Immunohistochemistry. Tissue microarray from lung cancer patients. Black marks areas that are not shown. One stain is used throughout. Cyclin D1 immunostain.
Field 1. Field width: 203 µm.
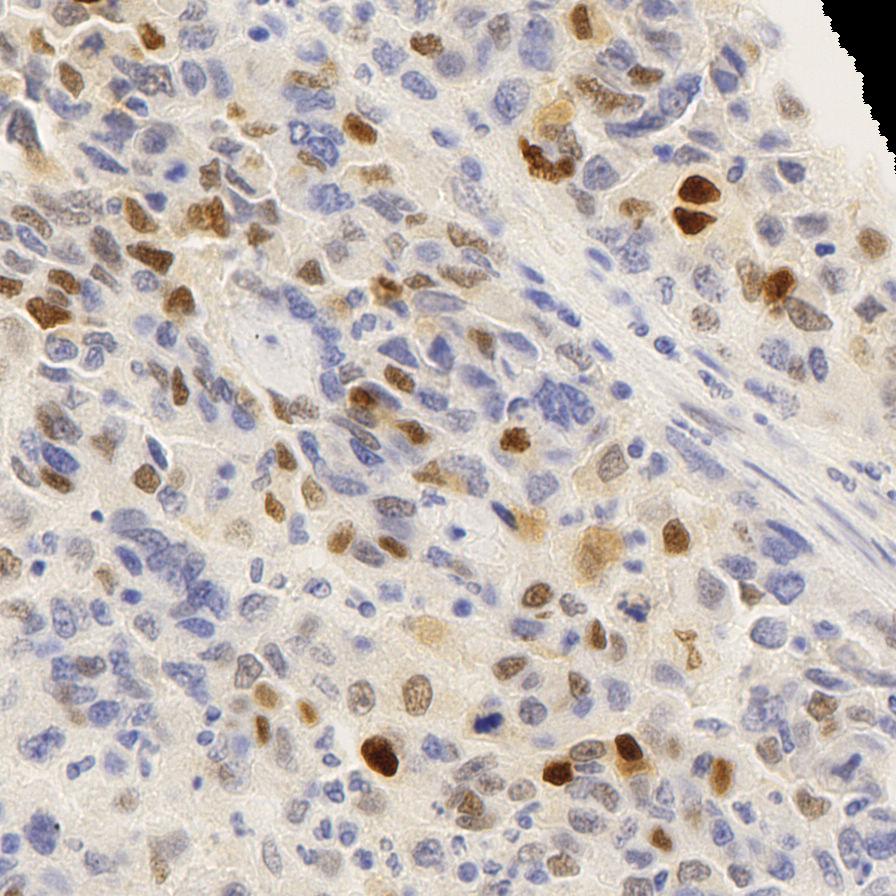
Tissue: tumor
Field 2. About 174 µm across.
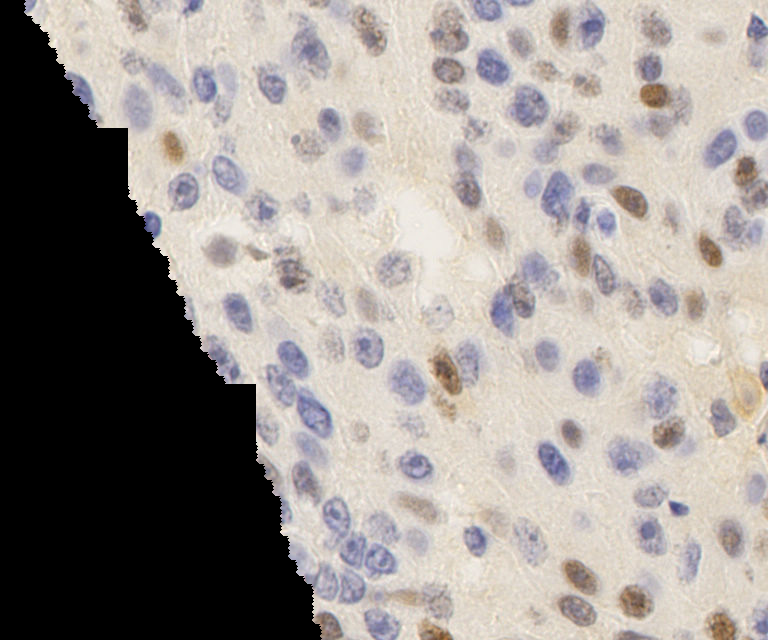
Tissue: tumor
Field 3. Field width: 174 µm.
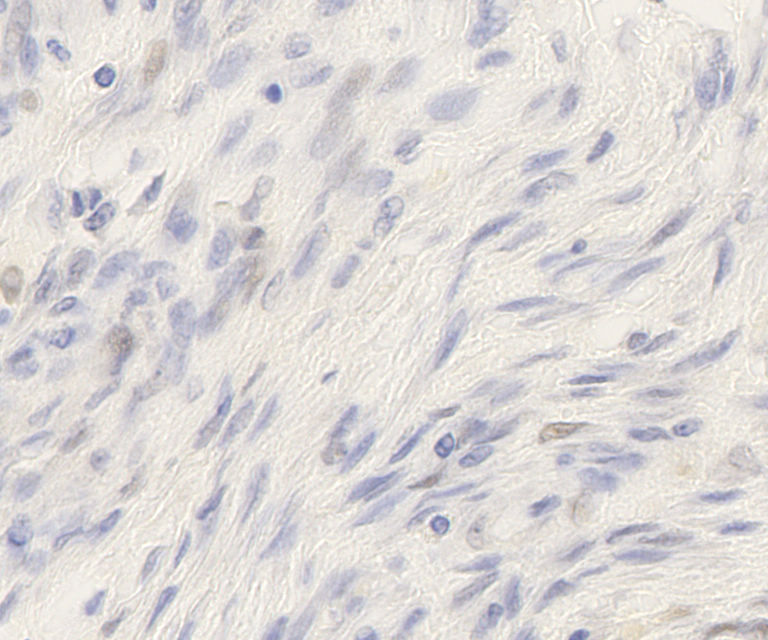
Tissue: stroma
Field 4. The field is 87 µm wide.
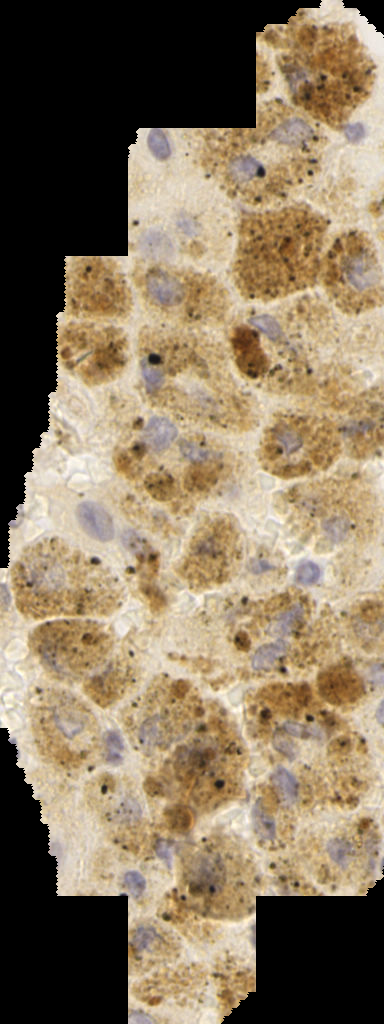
Tissue: immune cells